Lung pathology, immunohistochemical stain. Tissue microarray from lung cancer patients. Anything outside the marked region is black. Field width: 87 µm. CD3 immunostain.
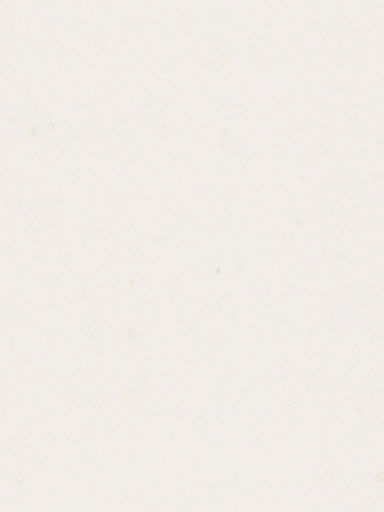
Background.